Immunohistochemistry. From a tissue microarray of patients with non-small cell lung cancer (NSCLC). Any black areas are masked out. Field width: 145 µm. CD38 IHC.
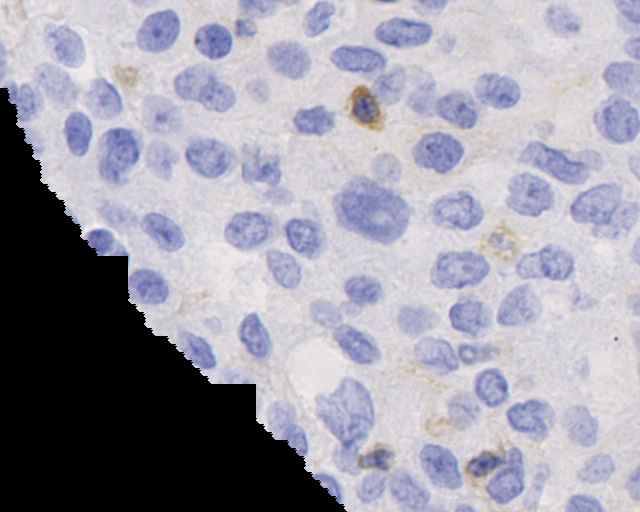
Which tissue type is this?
Tumor.